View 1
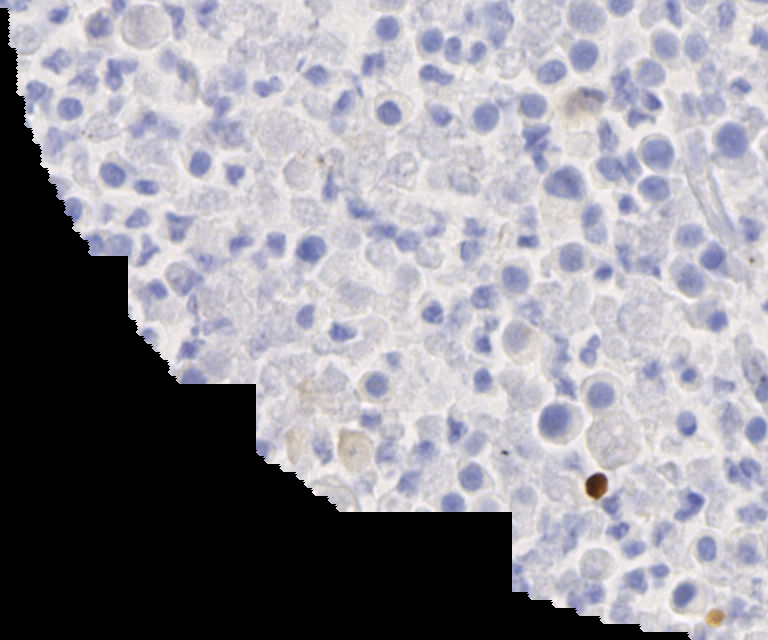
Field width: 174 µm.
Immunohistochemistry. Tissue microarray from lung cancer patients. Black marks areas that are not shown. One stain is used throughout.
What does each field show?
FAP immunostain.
Tumor cells.
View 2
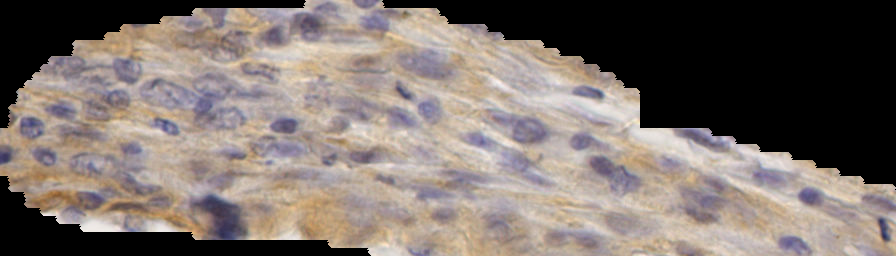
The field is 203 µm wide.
Stroma.
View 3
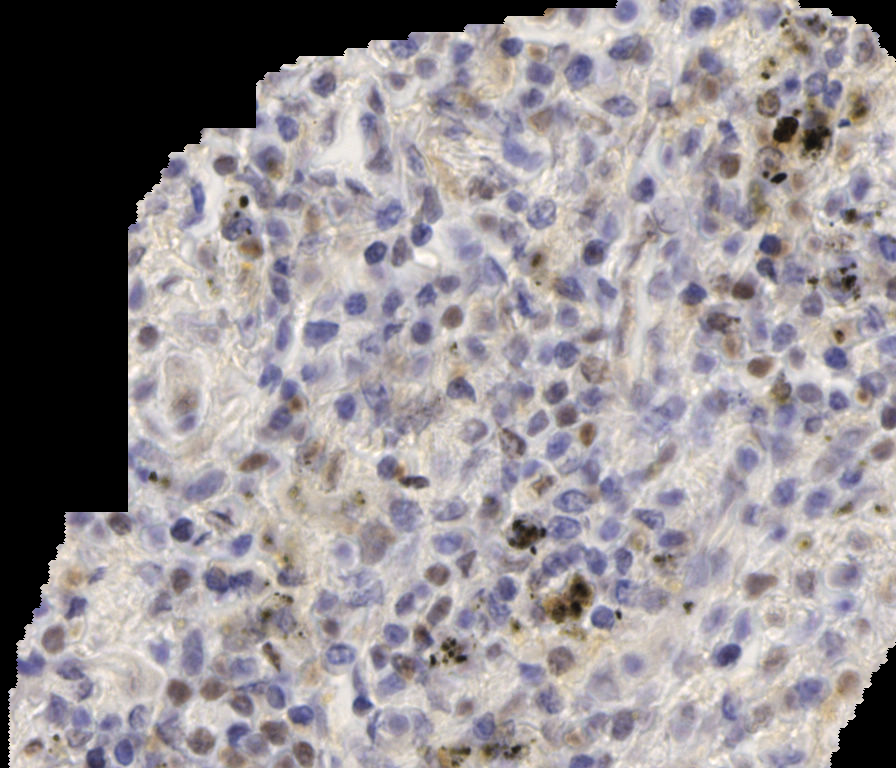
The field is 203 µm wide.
Immune cells.
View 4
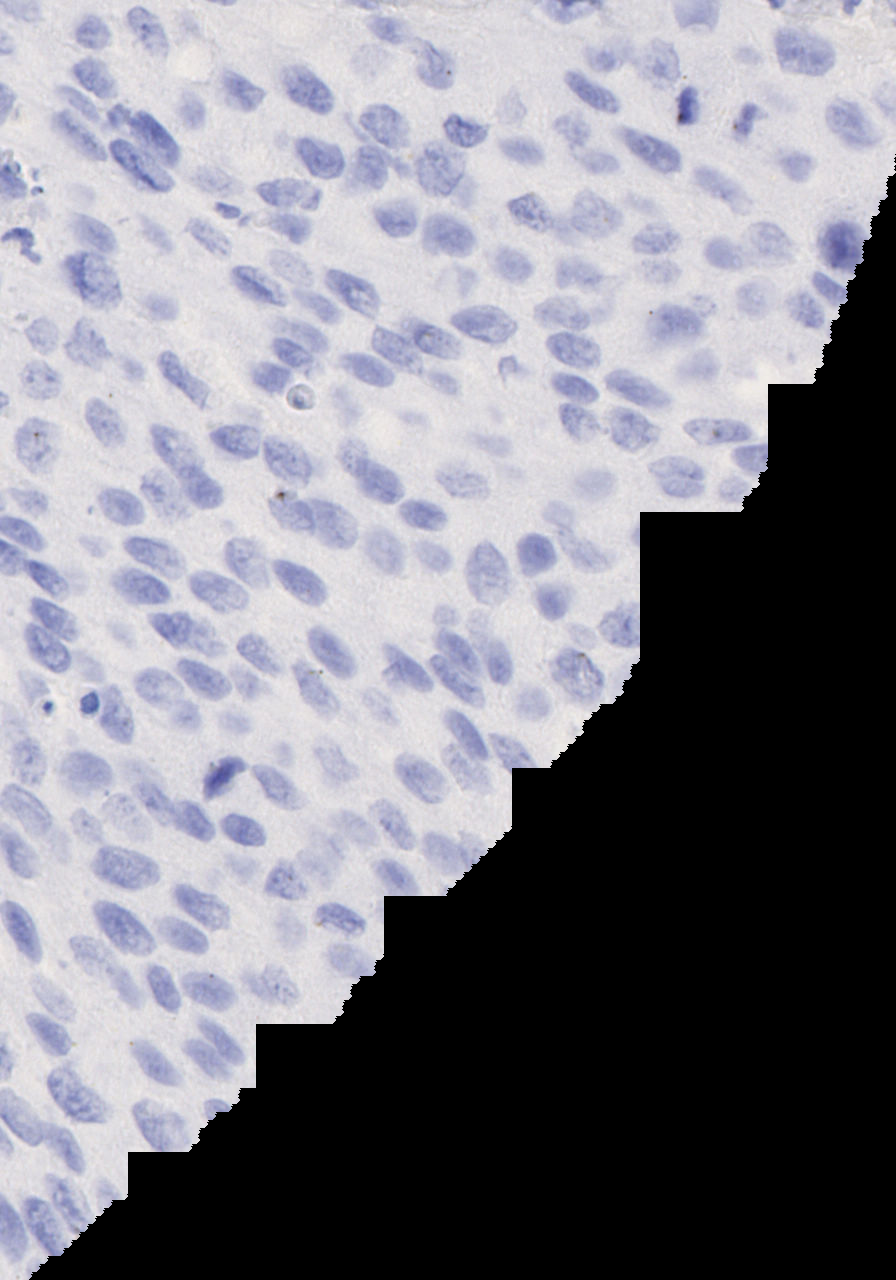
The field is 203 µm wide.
Tumor cells.